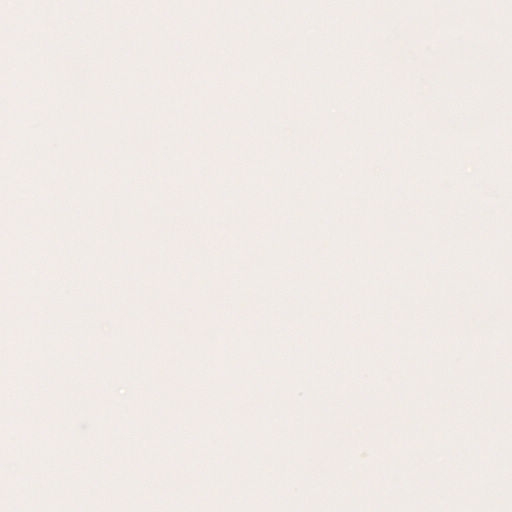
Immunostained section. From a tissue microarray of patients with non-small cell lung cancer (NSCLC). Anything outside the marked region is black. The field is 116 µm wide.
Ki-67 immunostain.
{"tissue": "background"}